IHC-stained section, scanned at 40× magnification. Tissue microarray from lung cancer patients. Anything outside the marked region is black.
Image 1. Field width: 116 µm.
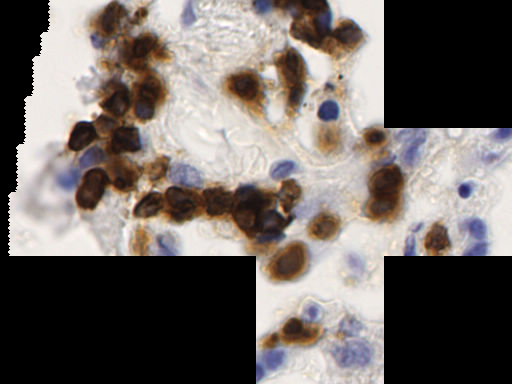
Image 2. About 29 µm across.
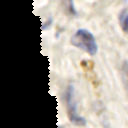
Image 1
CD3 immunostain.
{"tissue": "alveoli"}
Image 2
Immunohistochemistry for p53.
{"tissue": "alveoli"}